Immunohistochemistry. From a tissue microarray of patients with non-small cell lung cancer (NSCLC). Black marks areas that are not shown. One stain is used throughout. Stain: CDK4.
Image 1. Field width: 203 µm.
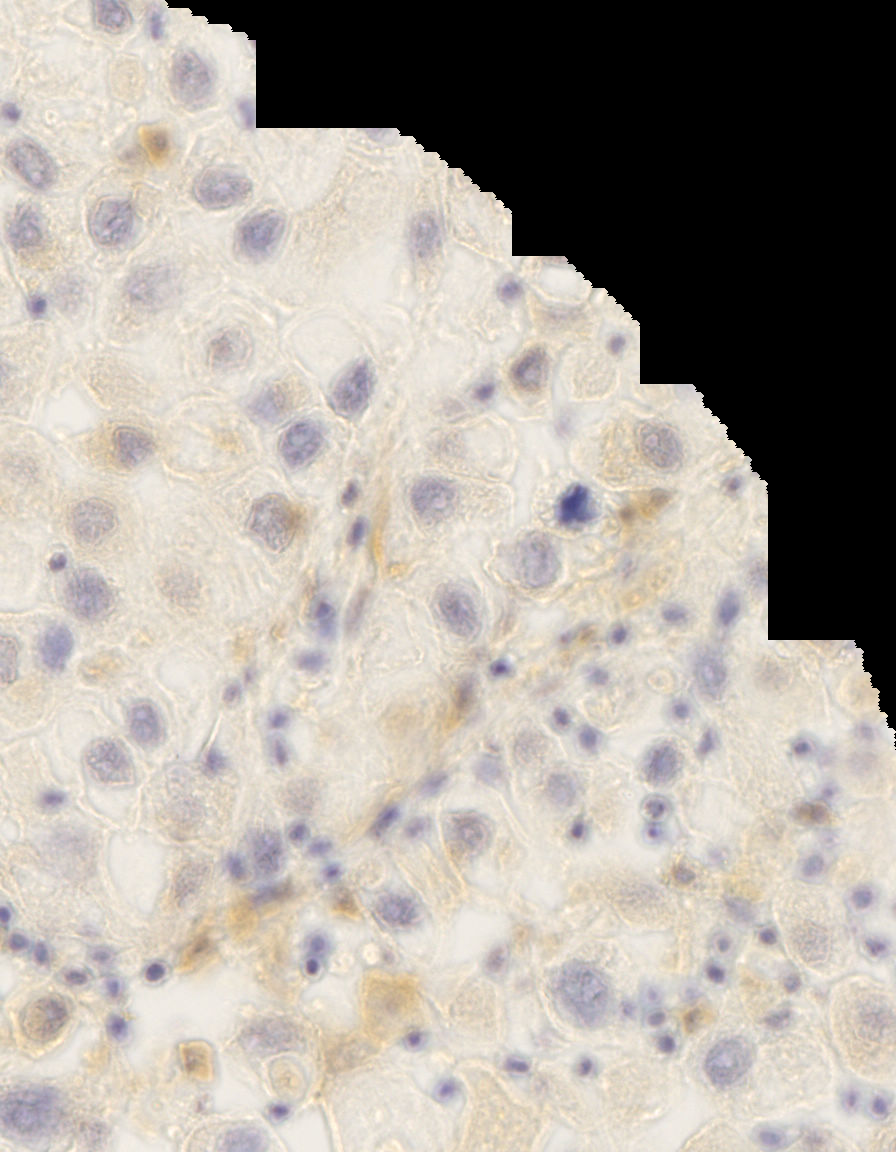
This field shows tumor tissue.
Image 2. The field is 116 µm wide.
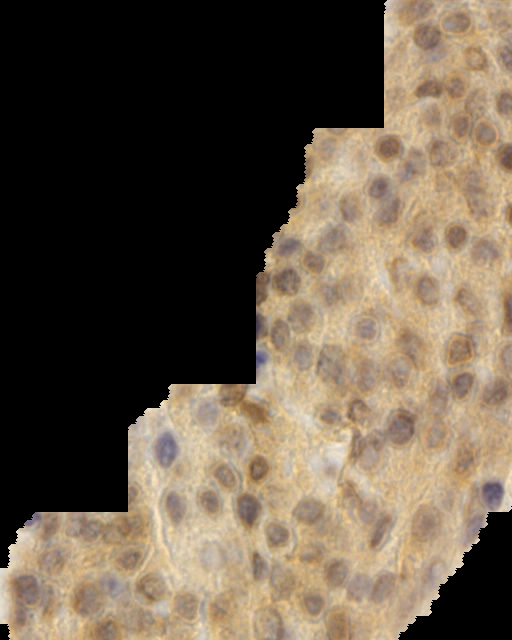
Tissue type: tumor tissue.
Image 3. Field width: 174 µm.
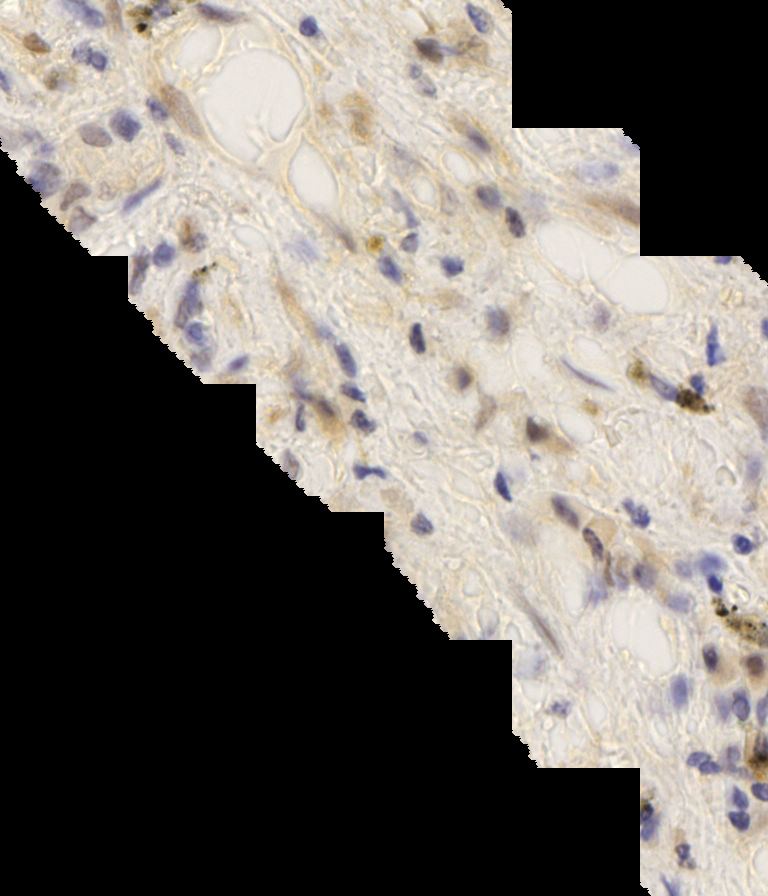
Predominantly stromal tissue.
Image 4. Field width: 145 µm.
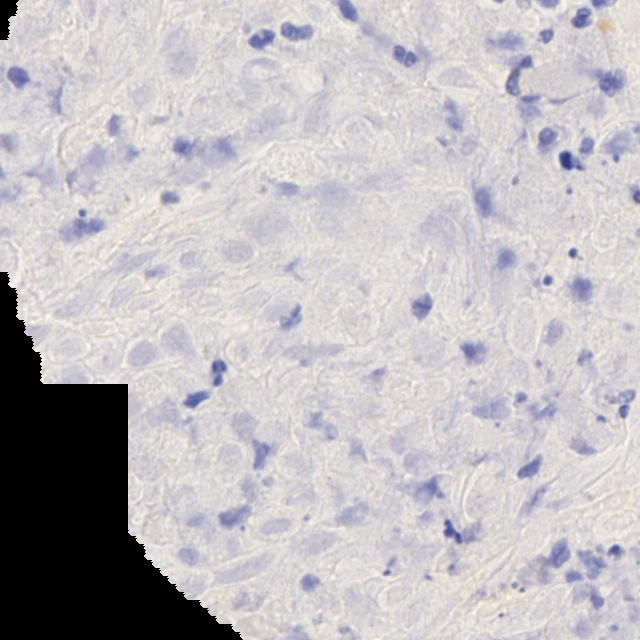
The region was marked as necrotic tissue.